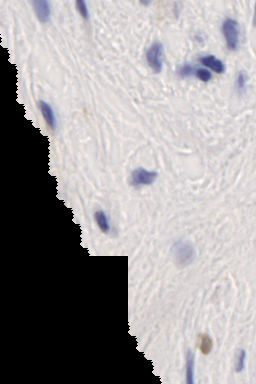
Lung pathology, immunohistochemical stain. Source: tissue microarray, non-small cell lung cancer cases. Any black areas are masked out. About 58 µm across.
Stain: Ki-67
Tissue: stroma